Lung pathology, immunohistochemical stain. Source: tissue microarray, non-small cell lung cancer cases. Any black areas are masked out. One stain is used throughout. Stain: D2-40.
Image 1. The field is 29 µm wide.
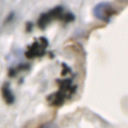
{"tissue": "alveoli"}
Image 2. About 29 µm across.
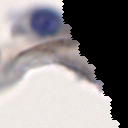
{"tissue": "alveoli"}